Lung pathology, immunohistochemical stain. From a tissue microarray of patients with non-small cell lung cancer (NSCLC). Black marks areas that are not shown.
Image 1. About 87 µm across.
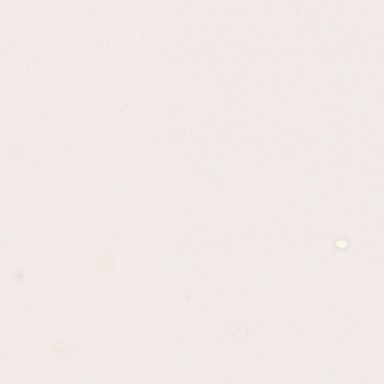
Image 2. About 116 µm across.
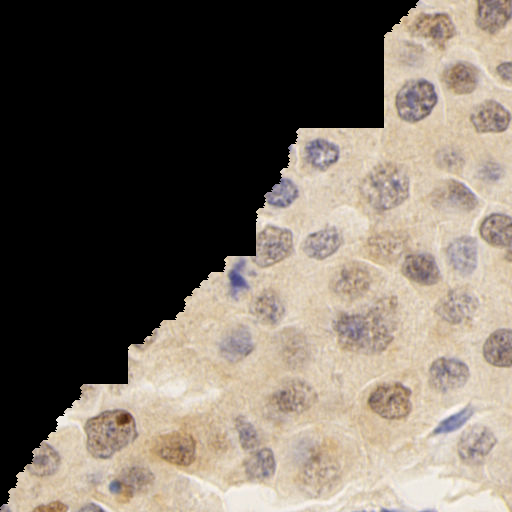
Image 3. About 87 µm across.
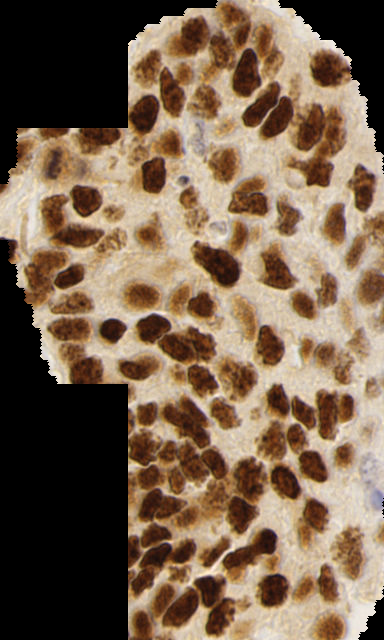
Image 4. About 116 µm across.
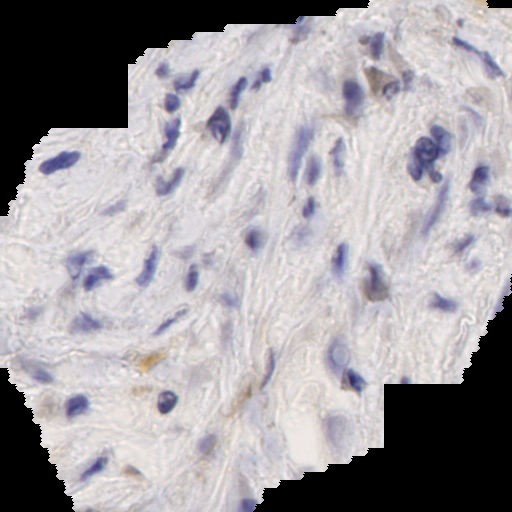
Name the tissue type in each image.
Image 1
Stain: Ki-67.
Background.
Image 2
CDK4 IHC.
Tumor tissue.
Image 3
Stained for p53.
Tumor tissue.
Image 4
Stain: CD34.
Stroma.